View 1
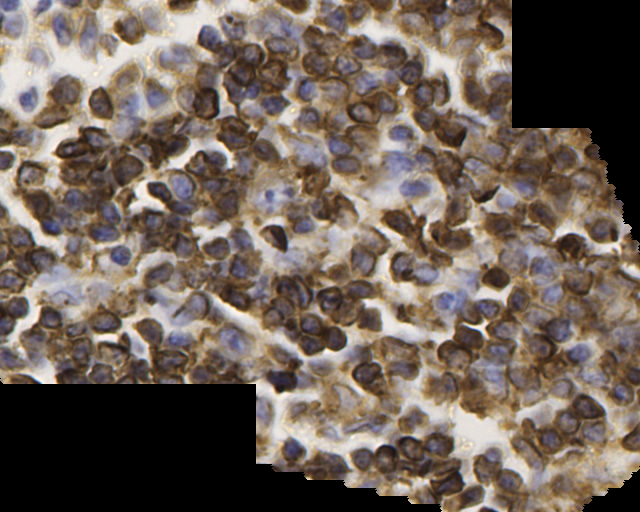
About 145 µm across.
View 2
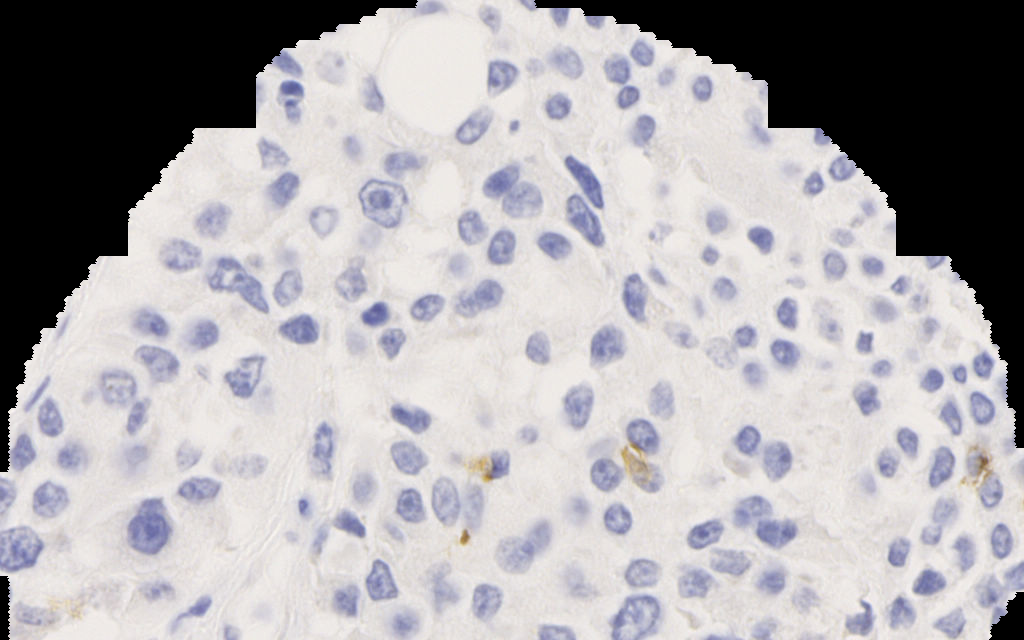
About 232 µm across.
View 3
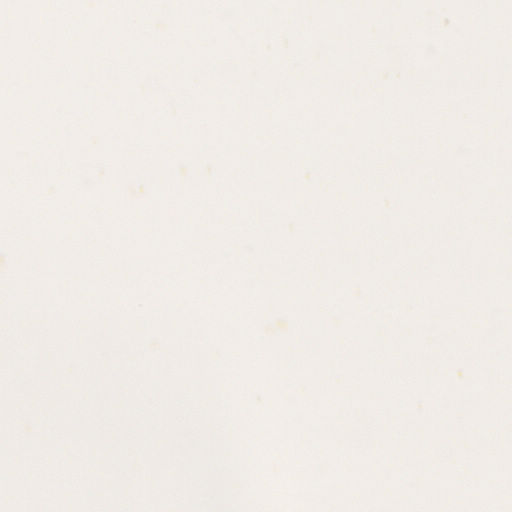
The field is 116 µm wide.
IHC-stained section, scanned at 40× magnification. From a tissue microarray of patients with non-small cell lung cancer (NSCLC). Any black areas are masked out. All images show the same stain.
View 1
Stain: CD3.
Predominantly immune cells.
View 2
Tissue type: tumor.
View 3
Labeled "background".